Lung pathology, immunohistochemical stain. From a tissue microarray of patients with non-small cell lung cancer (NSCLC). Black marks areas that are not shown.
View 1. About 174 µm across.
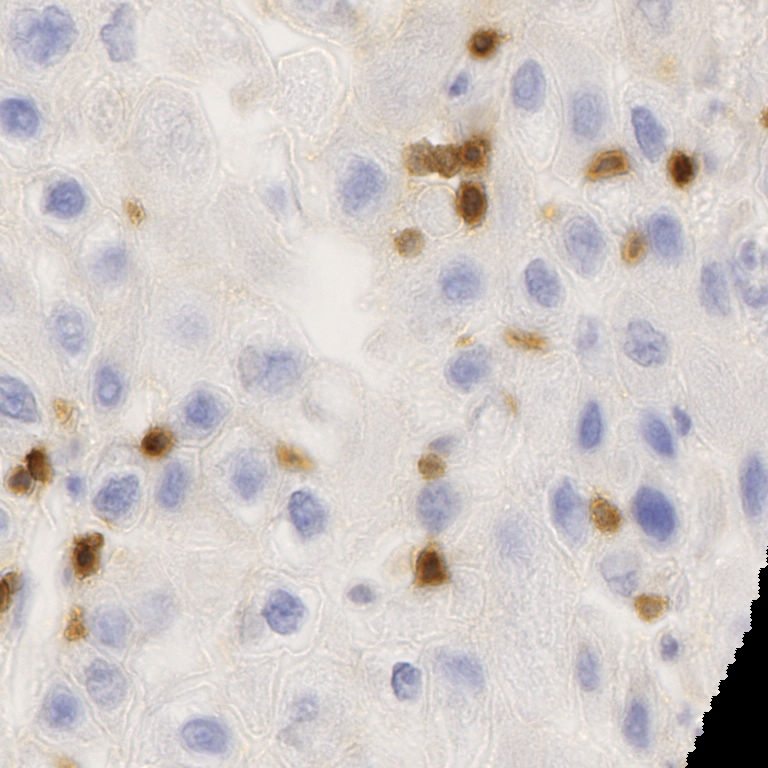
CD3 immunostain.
{"tissue": "tumor"}
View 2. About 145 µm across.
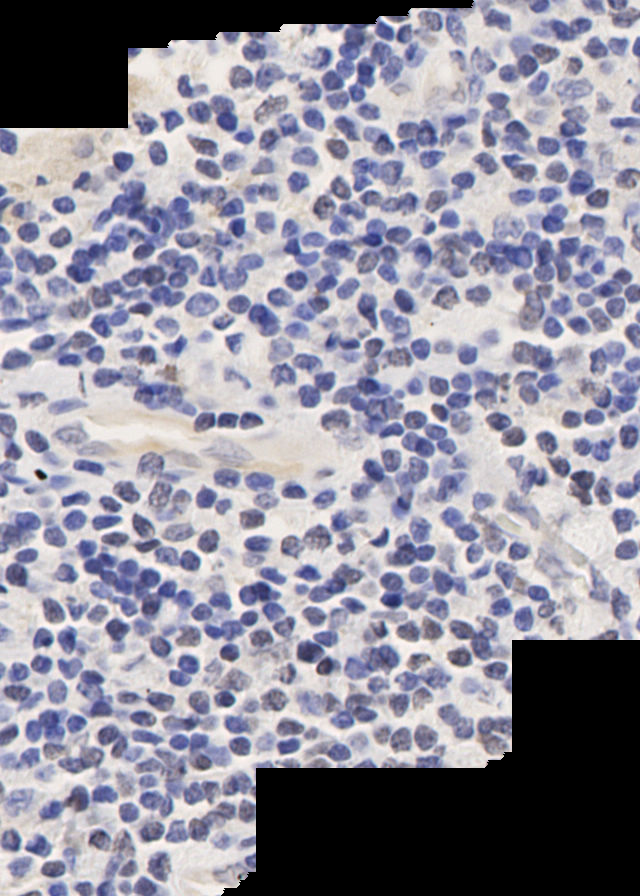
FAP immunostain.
{"tissue": "immune cells"}
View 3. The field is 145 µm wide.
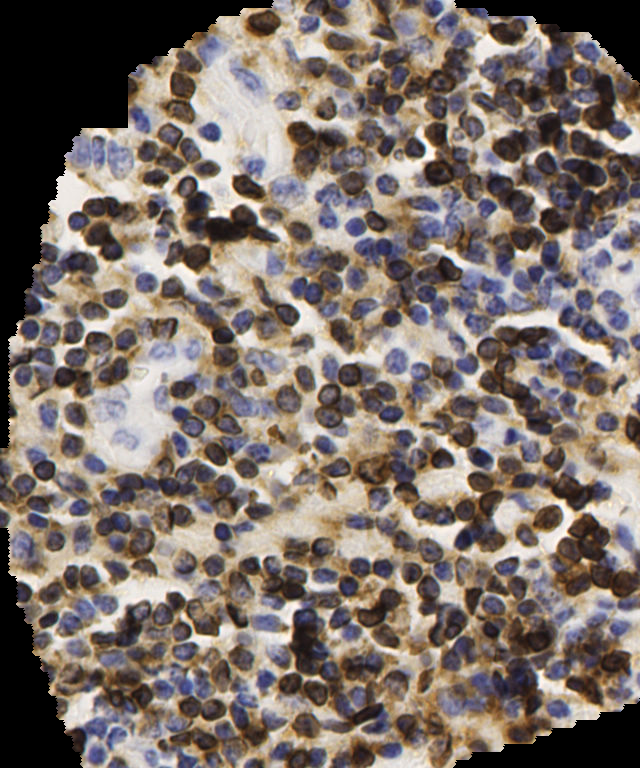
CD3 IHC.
{"tissue": "immune cells"}
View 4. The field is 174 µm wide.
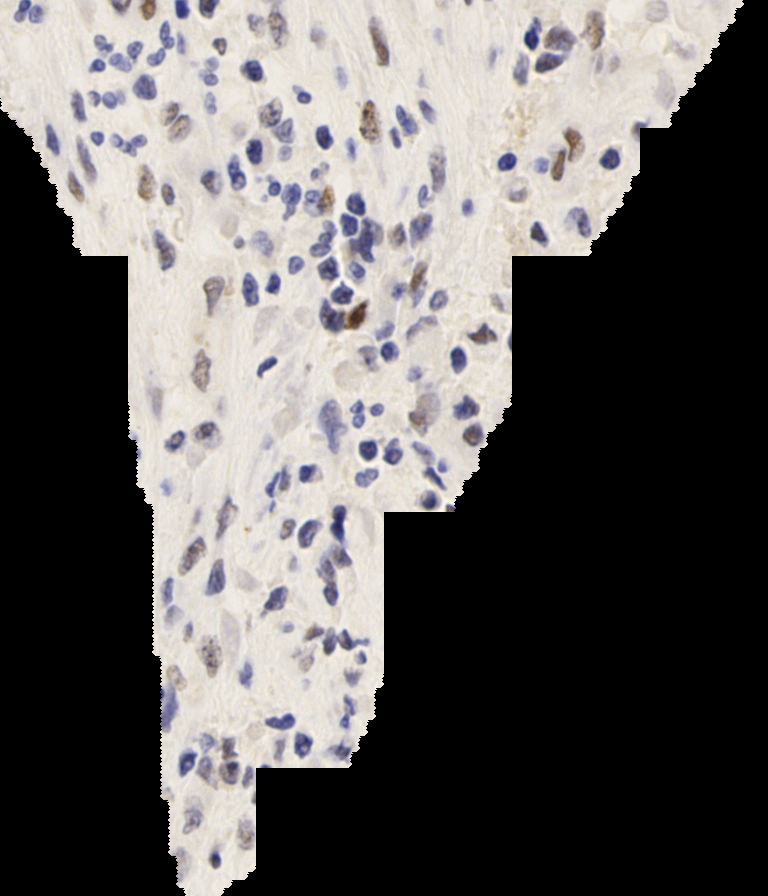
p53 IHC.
{"tissue": "stroma"}